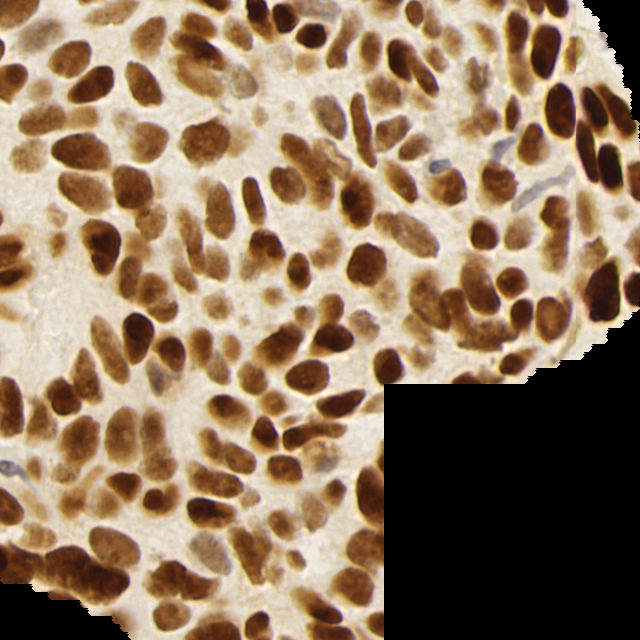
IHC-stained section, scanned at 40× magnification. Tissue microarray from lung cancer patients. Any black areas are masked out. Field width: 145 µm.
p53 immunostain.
Tumor cells.